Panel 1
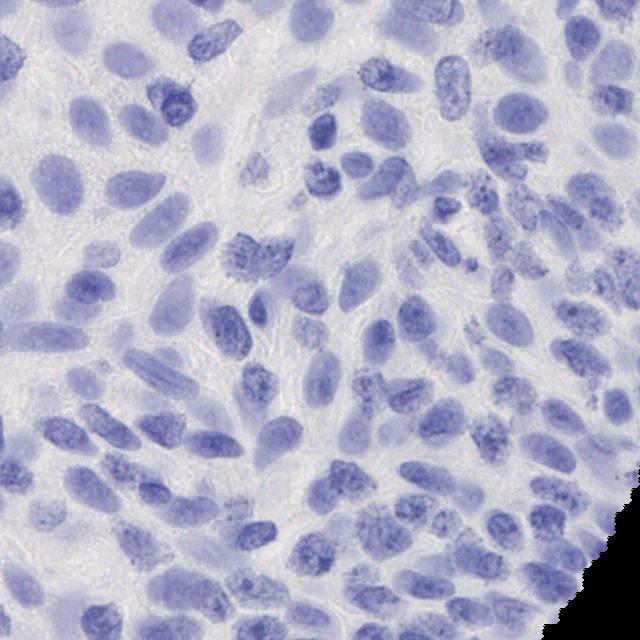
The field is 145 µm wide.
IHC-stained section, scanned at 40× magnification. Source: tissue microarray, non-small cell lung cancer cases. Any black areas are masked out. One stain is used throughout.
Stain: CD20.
Tissue type: tumor tissue.
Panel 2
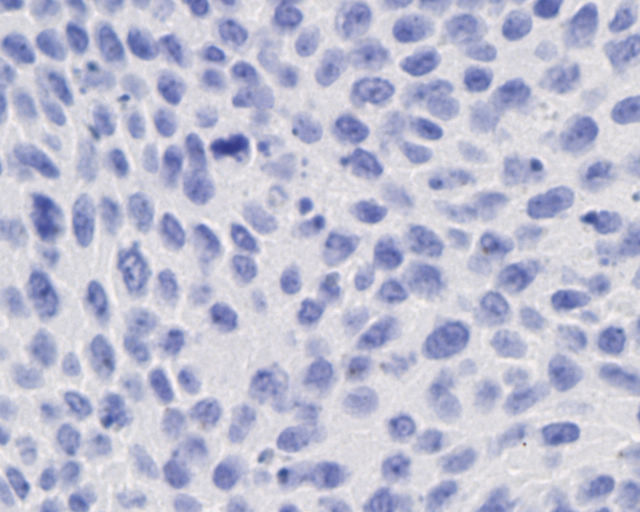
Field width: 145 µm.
Tissue type: tumor tissue.
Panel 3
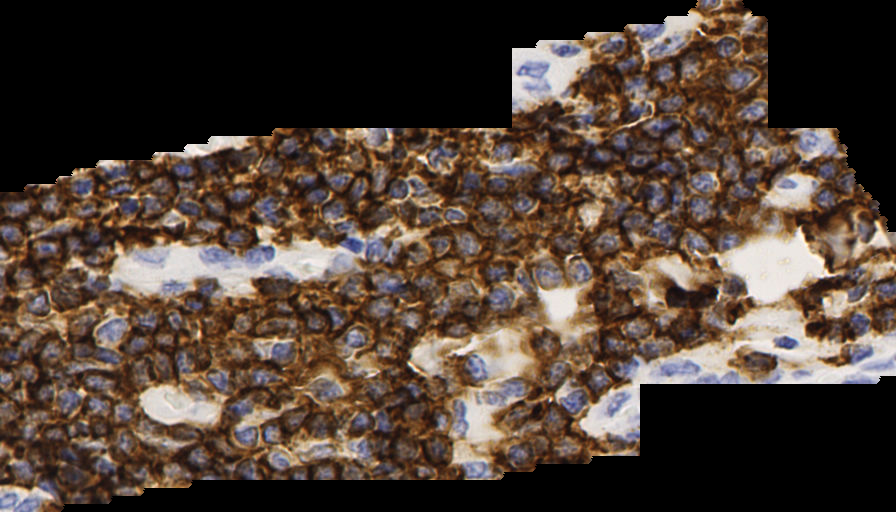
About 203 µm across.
Immune cells.
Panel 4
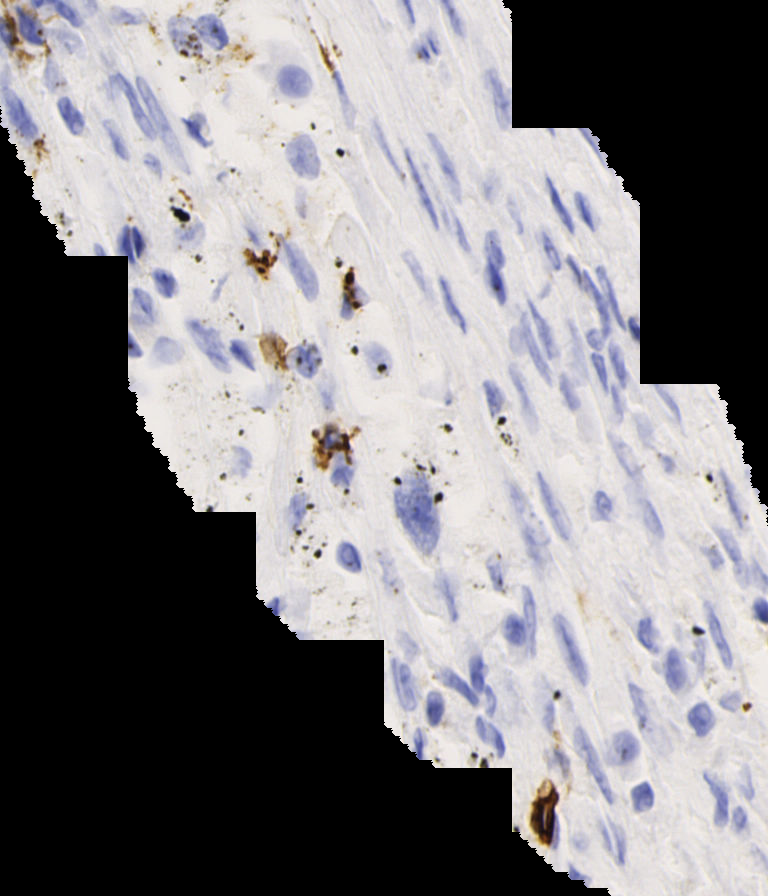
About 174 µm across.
Stromal tissue.